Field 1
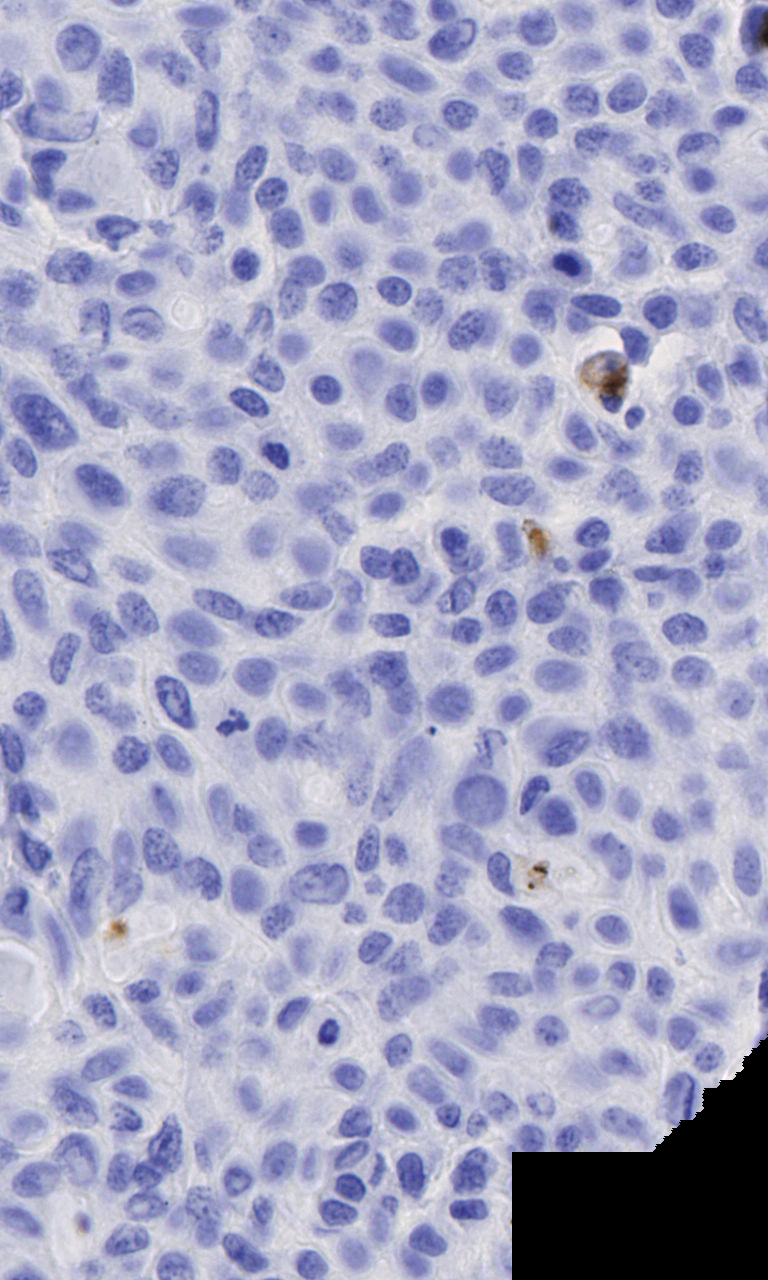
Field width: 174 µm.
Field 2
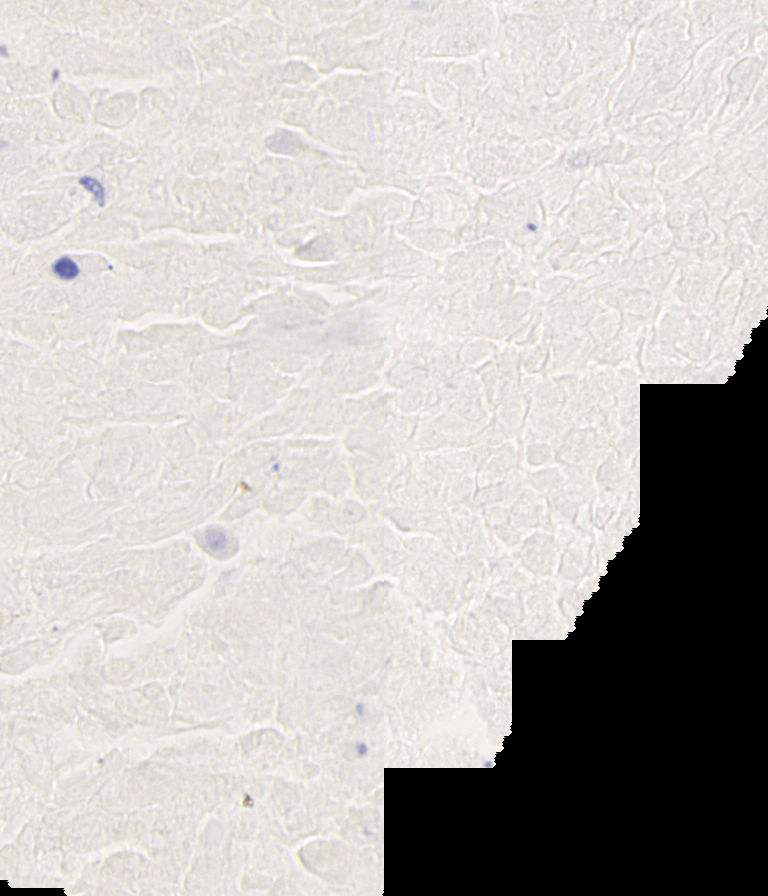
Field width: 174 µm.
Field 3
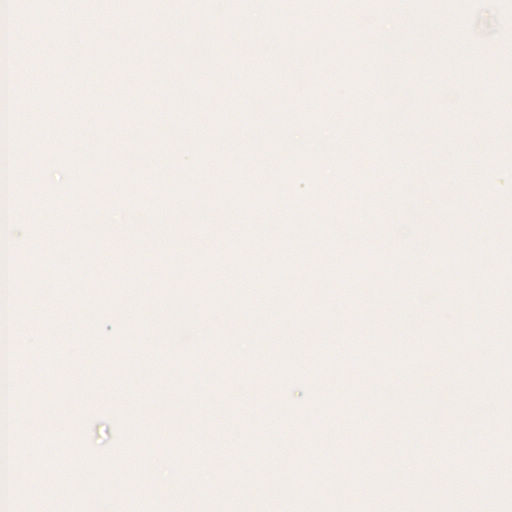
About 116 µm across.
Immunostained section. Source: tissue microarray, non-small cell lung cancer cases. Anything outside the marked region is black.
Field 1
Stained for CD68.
Tumor tissue.
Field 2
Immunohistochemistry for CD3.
The field consists mainly of necrotic tissue.
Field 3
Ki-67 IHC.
Labeled "background".